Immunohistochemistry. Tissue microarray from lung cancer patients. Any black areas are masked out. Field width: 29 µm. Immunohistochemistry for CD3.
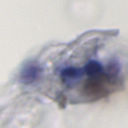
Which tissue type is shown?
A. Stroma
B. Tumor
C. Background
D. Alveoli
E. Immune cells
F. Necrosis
D. Alveoli